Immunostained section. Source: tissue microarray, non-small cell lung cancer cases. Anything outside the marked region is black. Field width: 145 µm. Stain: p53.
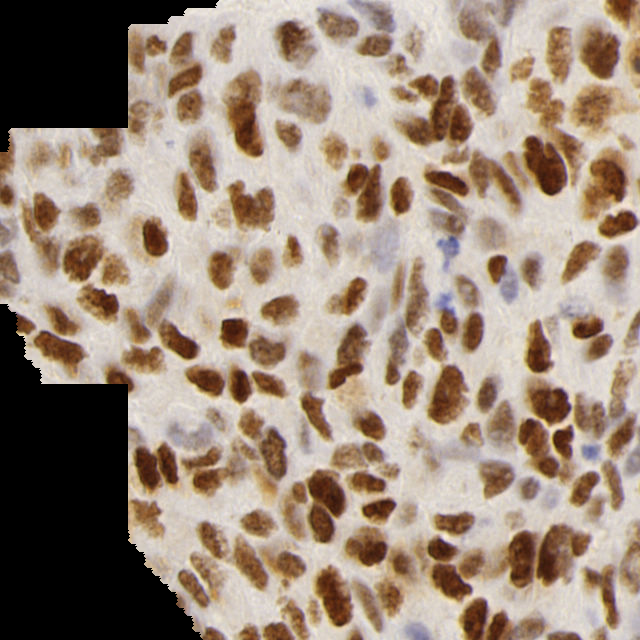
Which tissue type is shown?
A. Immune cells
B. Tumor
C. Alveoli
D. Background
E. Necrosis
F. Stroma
B. Tumor